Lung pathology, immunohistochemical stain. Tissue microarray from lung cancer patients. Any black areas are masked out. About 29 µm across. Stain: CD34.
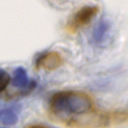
Tissue: alveoli